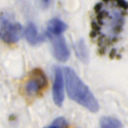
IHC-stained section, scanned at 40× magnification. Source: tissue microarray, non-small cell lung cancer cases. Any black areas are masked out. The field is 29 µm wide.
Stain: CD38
Tissue: alveoli